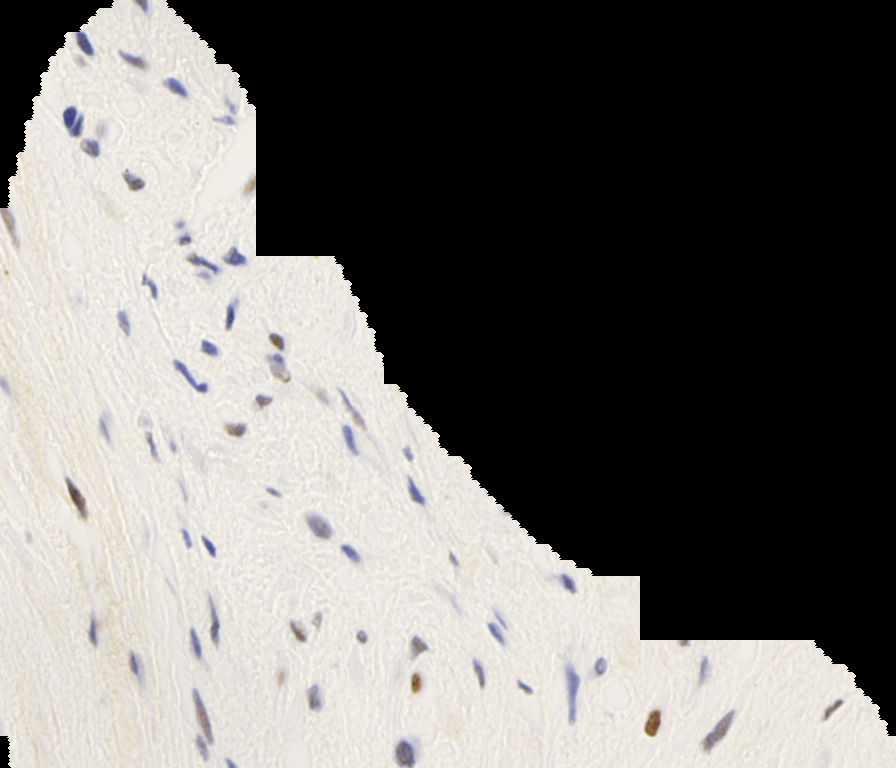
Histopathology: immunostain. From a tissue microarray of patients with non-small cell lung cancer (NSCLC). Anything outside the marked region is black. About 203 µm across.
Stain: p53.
The region was marked as stroma.